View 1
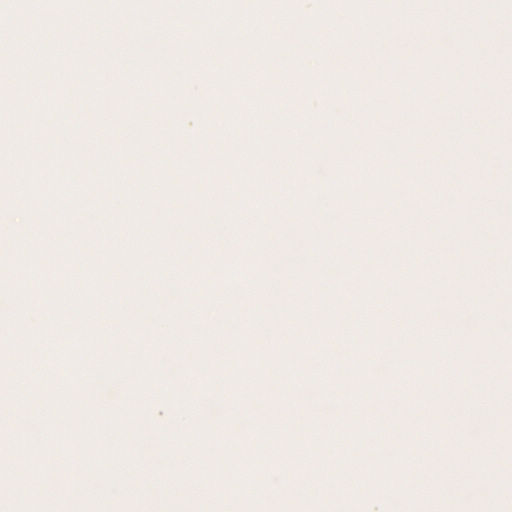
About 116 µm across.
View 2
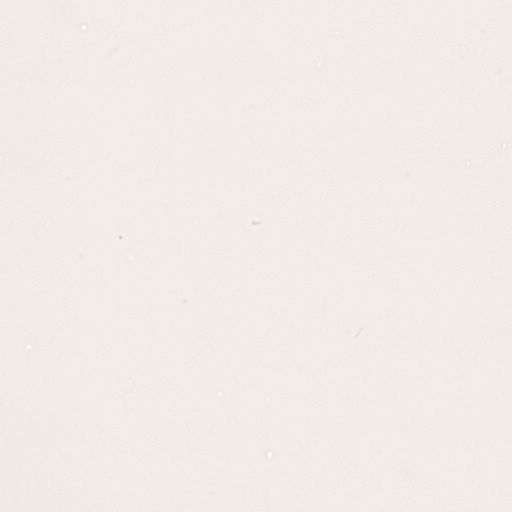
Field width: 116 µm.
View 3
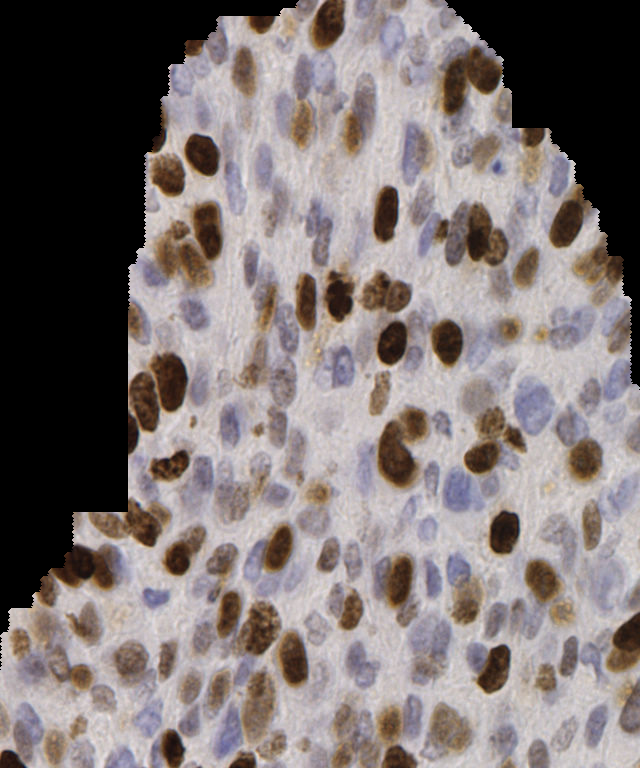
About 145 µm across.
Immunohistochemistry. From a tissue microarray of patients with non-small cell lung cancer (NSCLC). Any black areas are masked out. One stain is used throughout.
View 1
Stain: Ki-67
Tissue: background
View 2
Tissue: background
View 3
Tissue: tumor